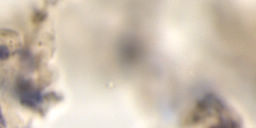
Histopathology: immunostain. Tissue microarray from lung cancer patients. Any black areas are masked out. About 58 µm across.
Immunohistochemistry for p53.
The field consists mainly of alveolar tissue.